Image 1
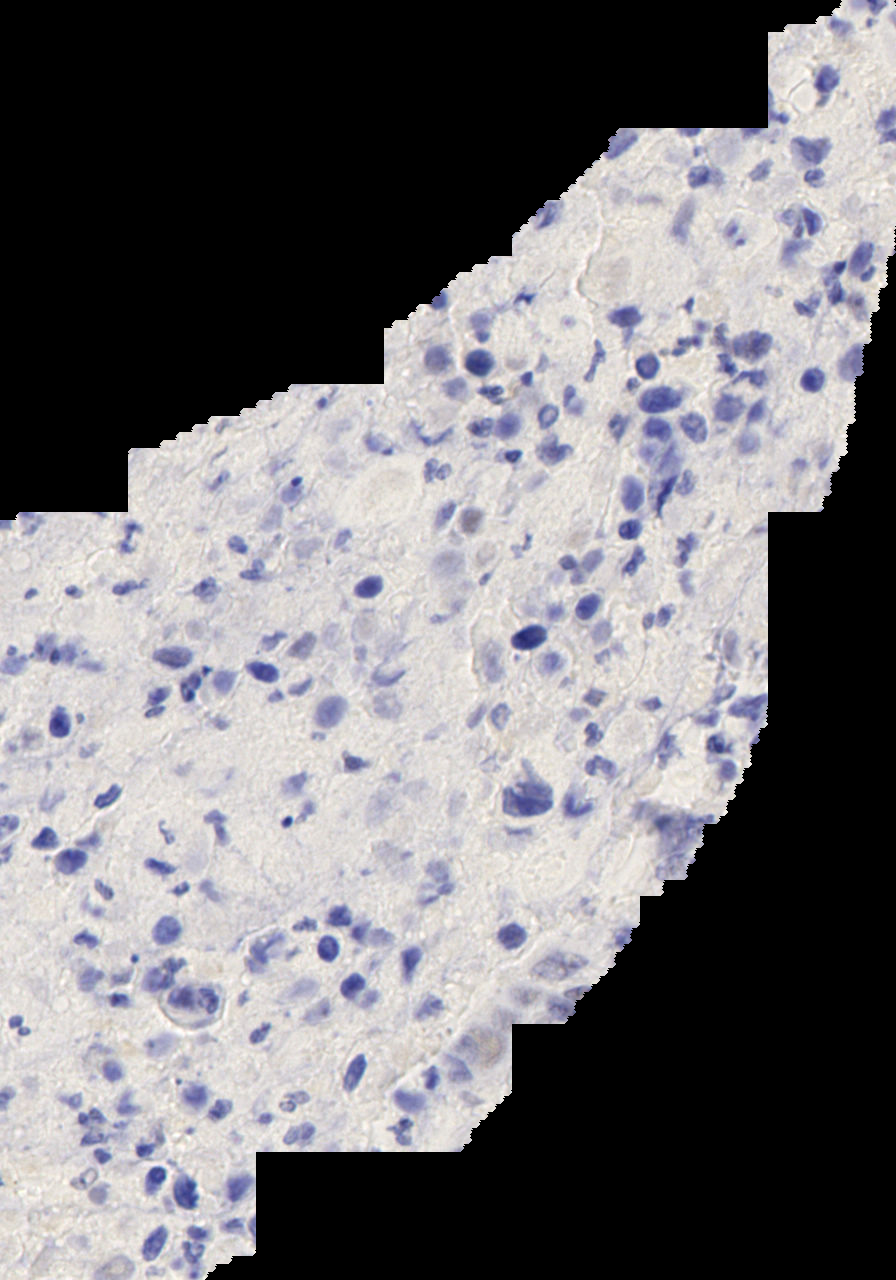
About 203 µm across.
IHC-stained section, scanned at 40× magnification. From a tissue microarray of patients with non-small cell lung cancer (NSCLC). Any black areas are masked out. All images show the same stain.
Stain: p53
Tissue: stroma
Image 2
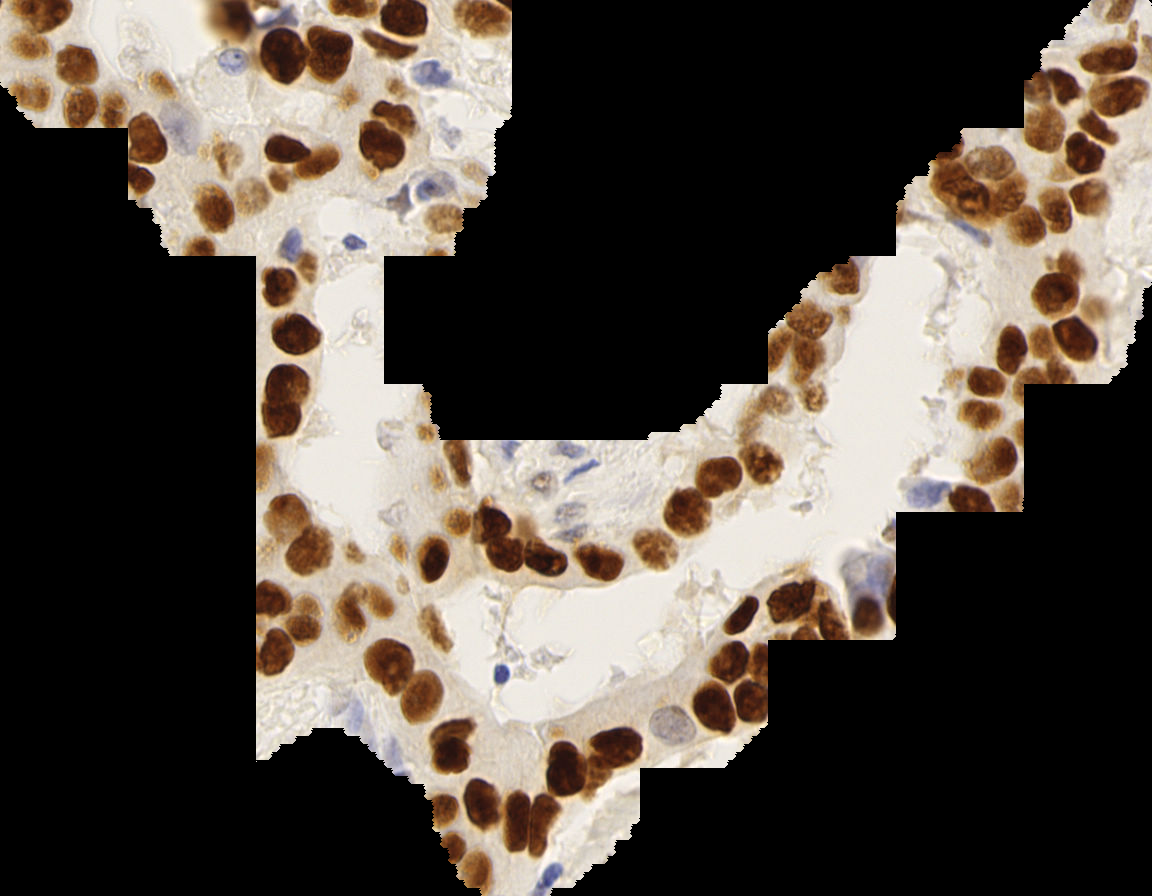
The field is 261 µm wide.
Tissue: tumor